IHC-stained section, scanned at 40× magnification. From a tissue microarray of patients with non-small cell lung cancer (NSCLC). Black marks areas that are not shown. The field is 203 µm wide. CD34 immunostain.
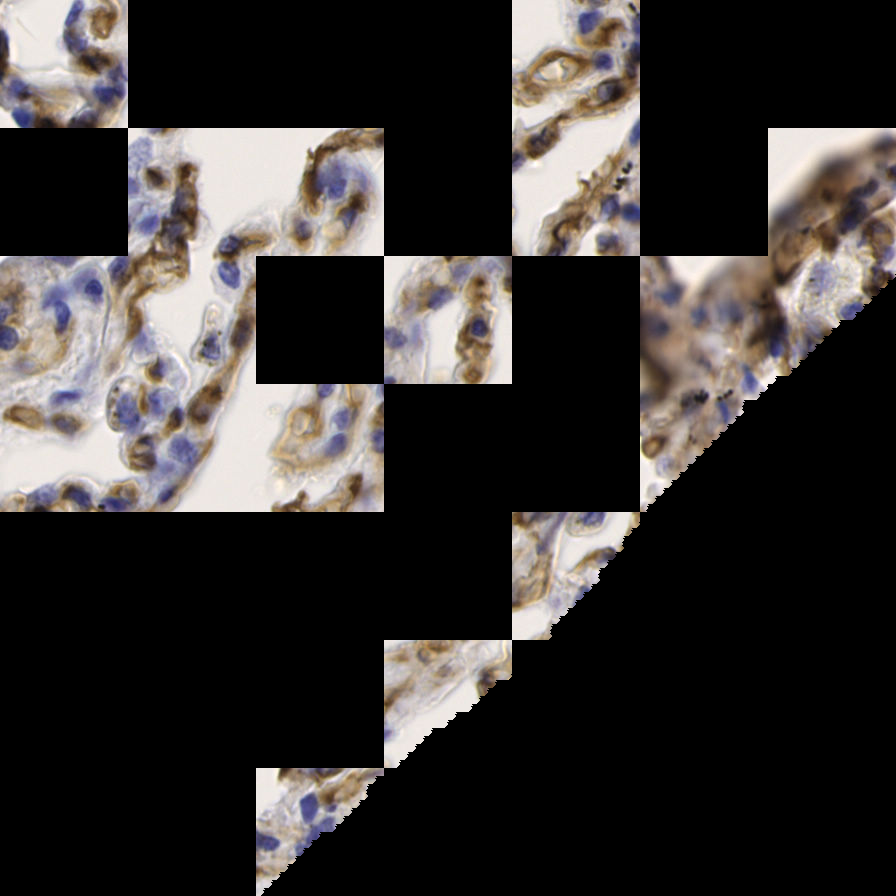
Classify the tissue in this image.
Alveolar tissue.